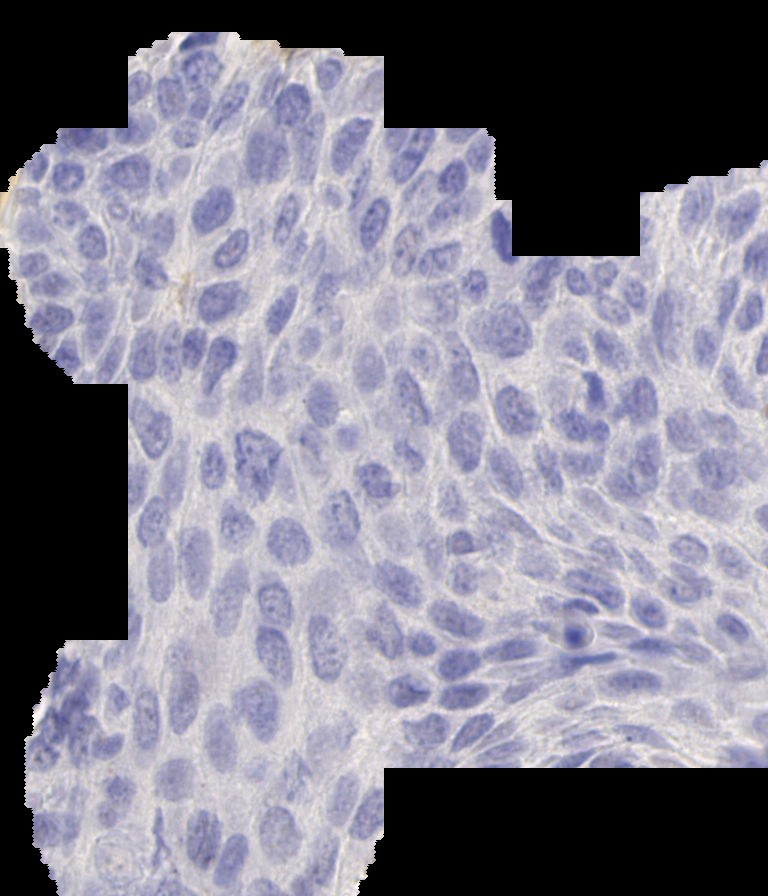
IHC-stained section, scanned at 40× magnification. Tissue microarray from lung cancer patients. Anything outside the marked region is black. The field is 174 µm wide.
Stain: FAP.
Predominantly tumor tissue.